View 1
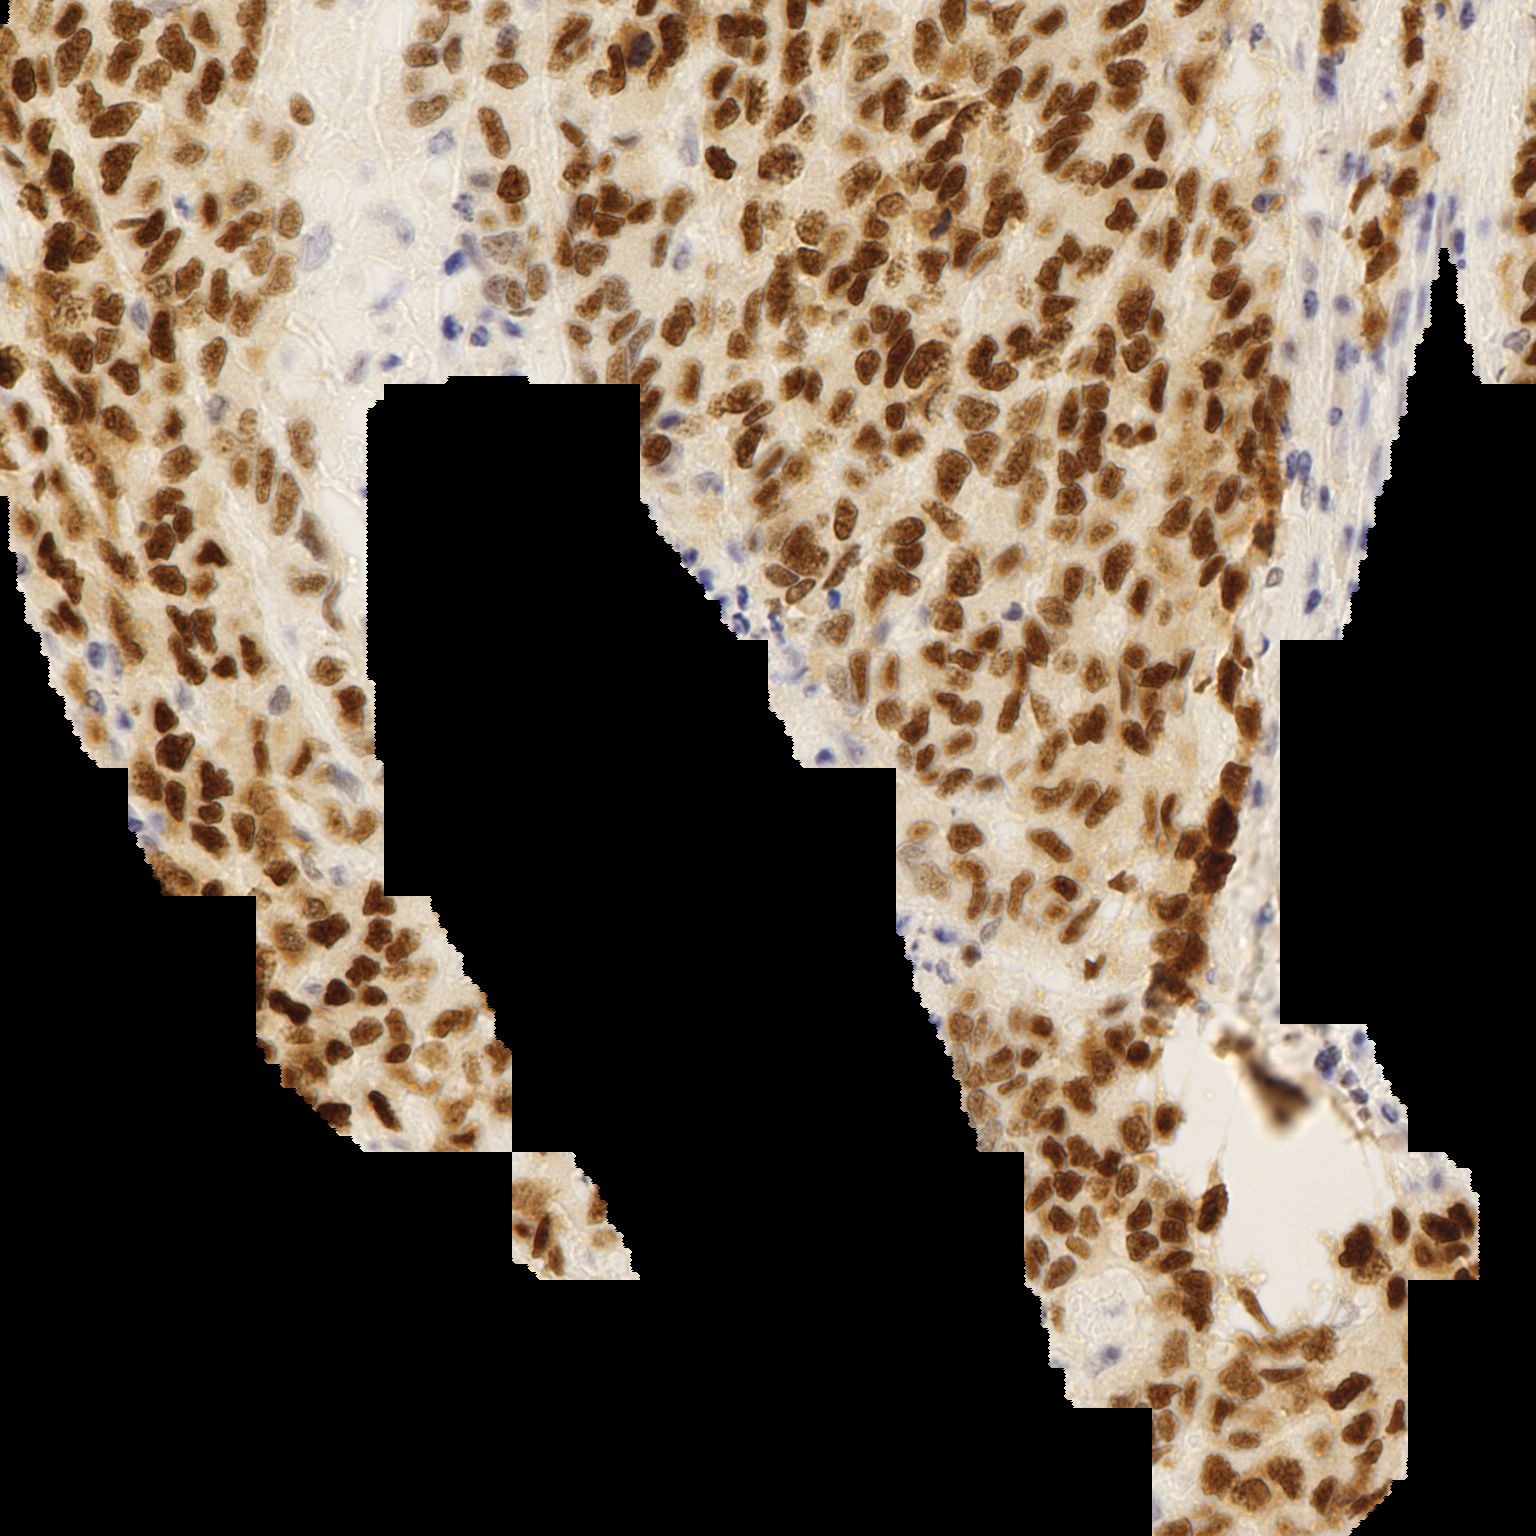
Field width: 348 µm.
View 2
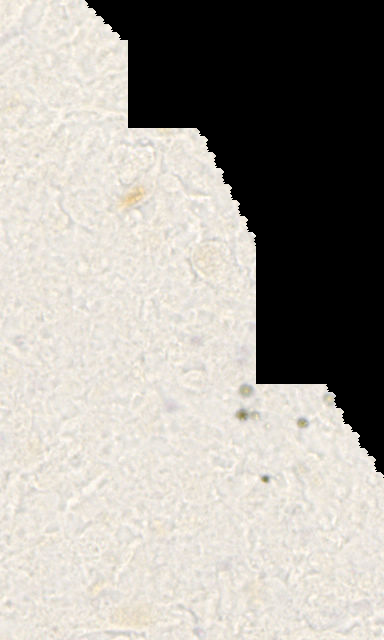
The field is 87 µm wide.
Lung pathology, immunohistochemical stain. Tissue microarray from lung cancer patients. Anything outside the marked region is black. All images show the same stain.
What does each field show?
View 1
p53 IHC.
Tumor.
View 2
Necrosis.